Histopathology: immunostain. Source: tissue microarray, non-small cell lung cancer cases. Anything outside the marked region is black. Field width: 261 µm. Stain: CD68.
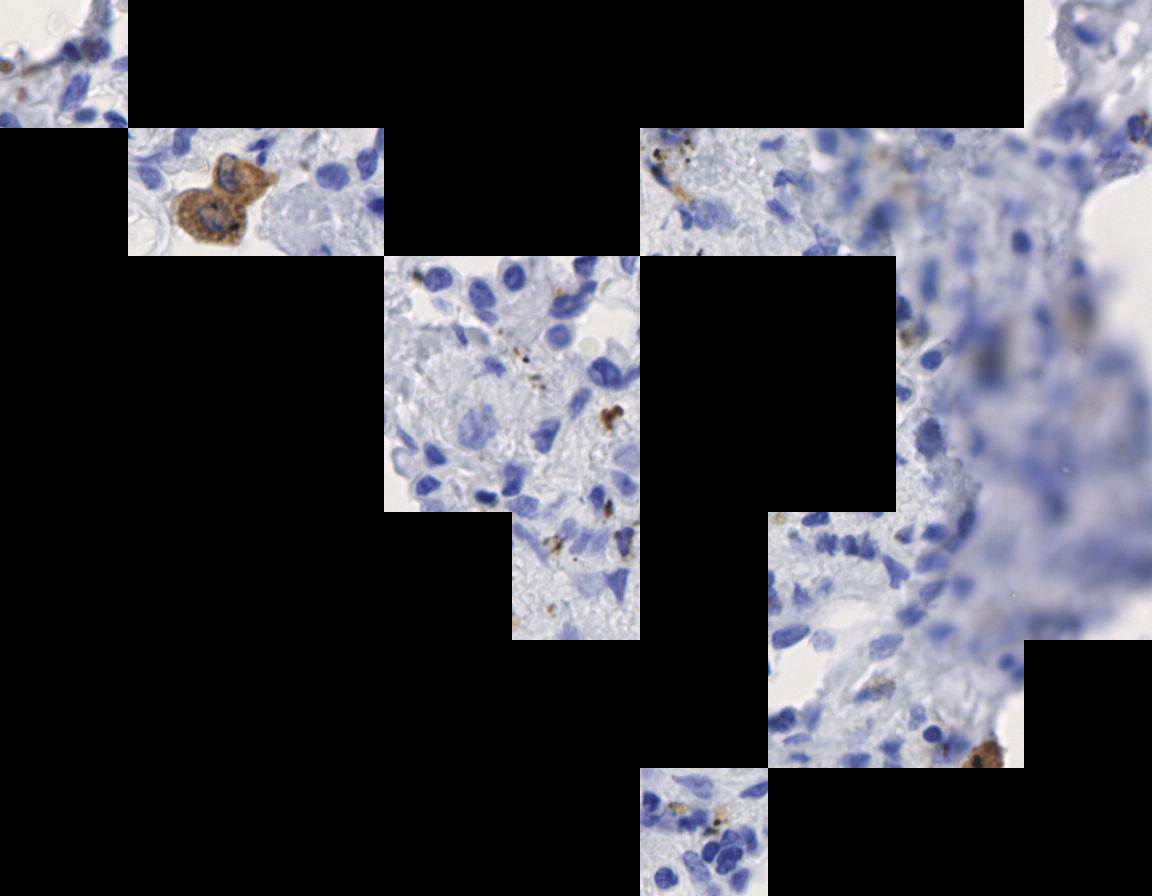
This field shows alveolar tissue.